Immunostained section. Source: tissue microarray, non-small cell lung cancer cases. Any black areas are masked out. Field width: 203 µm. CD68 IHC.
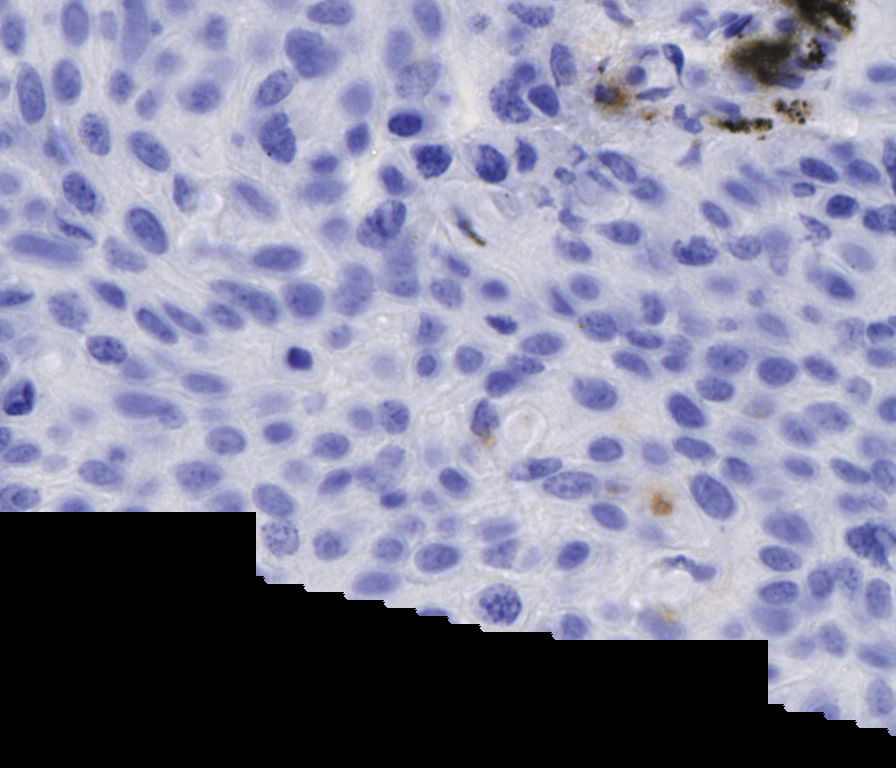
Tissue type: tumor tissue.